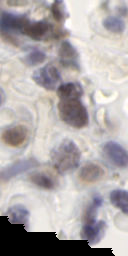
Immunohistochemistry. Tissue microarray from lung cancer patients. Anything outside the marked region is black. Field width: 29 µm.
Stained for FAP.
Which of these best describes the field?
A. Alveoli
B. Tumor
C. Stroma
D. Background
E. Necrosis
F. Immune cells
A. Alveoli